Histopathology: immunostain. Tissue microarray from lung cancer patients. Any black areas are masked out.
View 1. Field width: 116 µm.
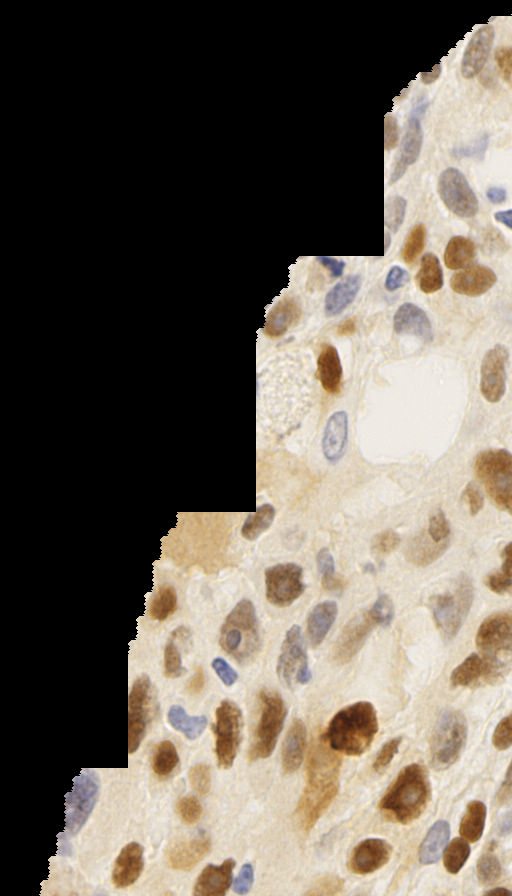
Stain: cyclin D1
Tissue: tumor
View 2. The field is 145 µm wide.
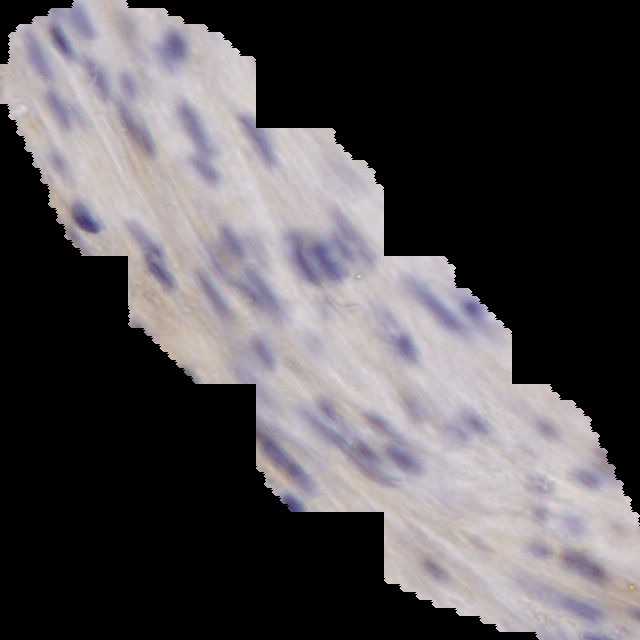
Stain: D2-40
Tissue: stroma
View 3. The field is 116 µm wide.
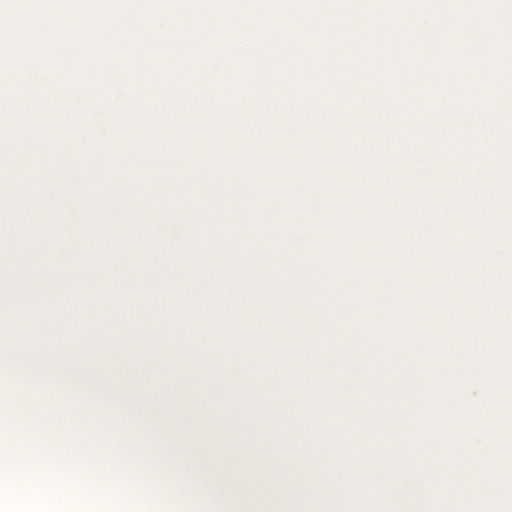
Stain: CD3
Tissue: background
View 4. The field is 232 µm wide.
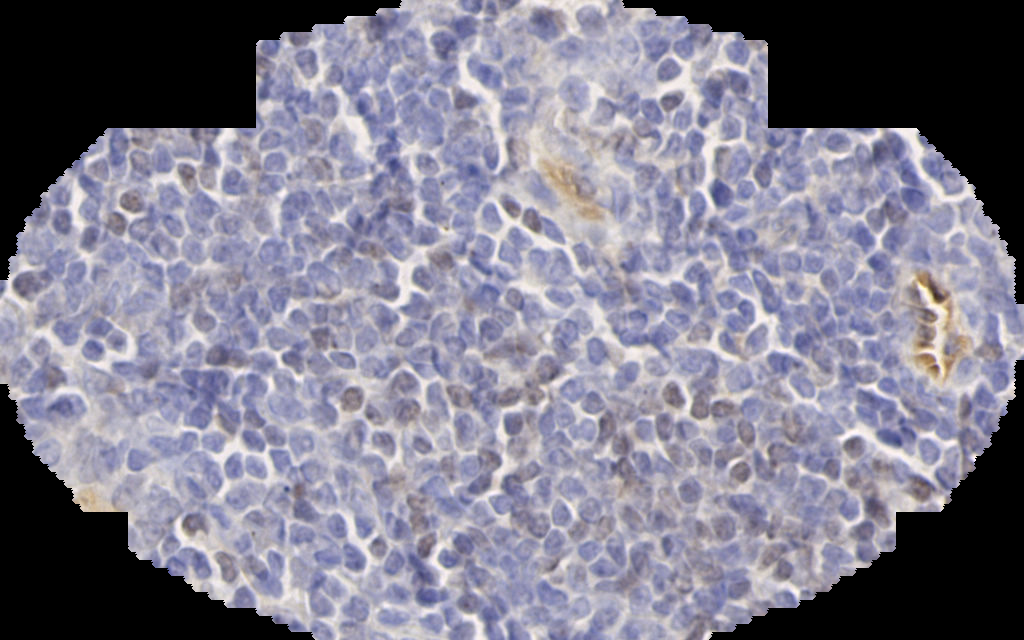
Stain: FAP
Tissue: immune cells